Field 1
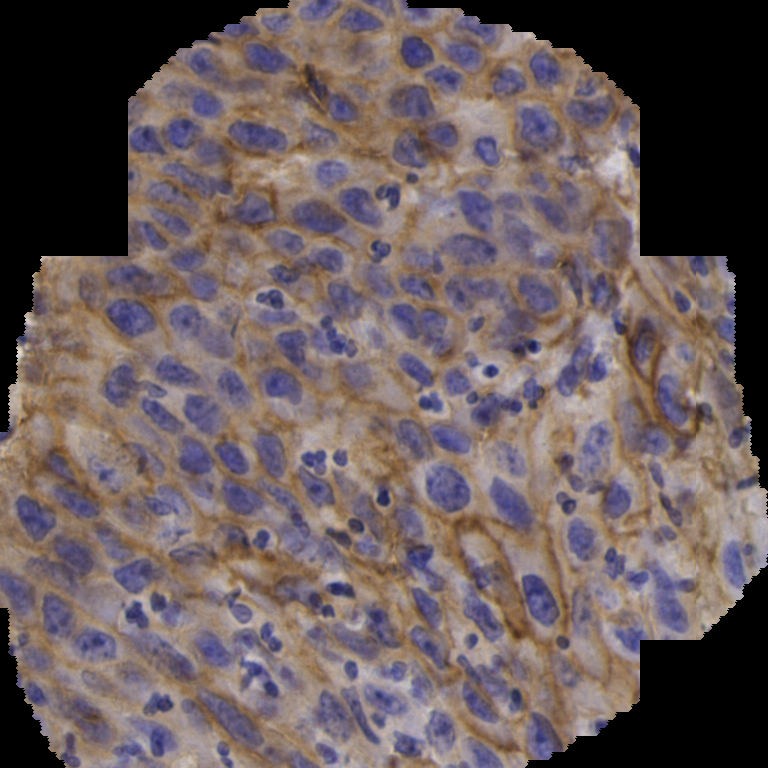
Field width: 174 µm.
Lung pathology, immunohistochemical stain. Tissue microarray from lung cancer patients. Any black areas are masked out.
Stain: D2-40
Tissue: tumor
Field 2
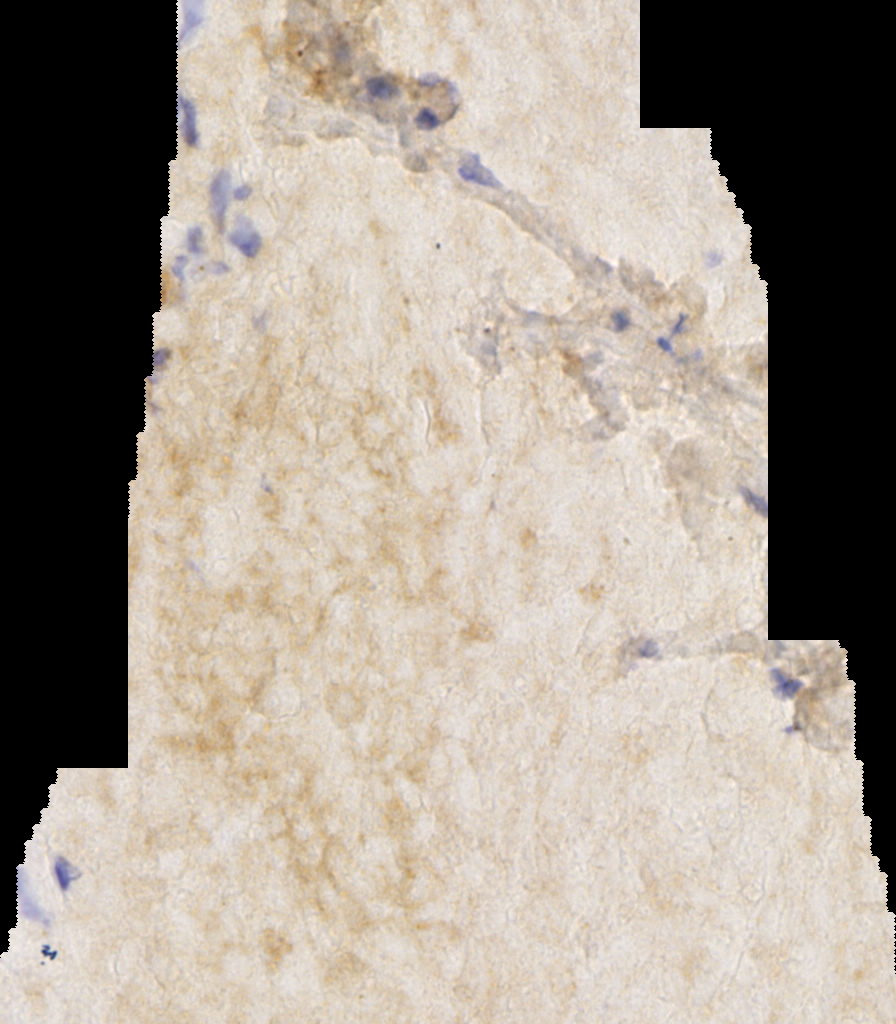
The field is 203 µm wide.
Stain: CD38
Tissue: necrosis